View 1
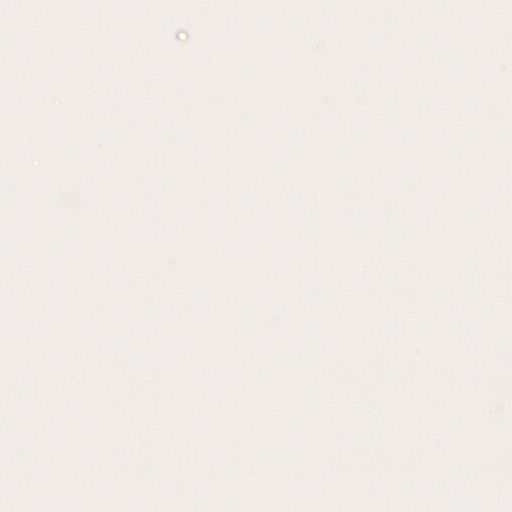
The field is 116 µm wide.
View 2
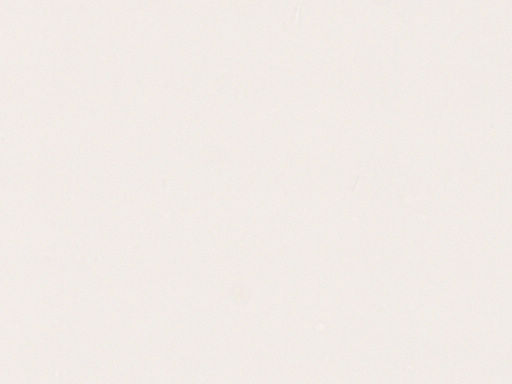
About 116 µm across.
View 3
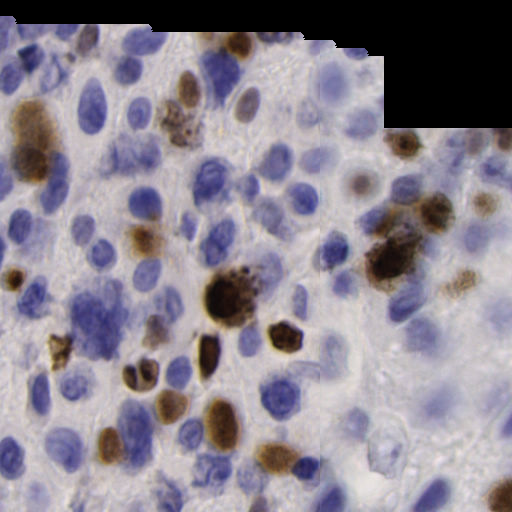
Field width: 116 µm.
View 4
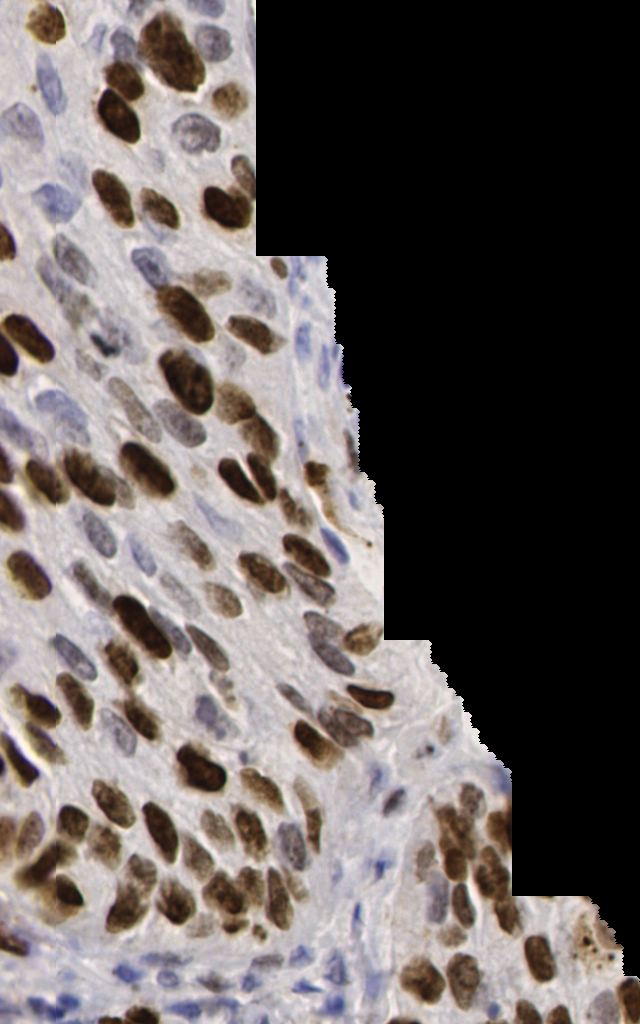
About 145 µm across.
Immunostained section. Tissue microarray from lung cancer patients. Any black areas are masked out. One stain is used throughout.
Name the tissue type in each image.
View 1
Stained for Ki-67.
Background.
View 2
Background.
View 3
Tumor cells.
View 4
Tumor cells.